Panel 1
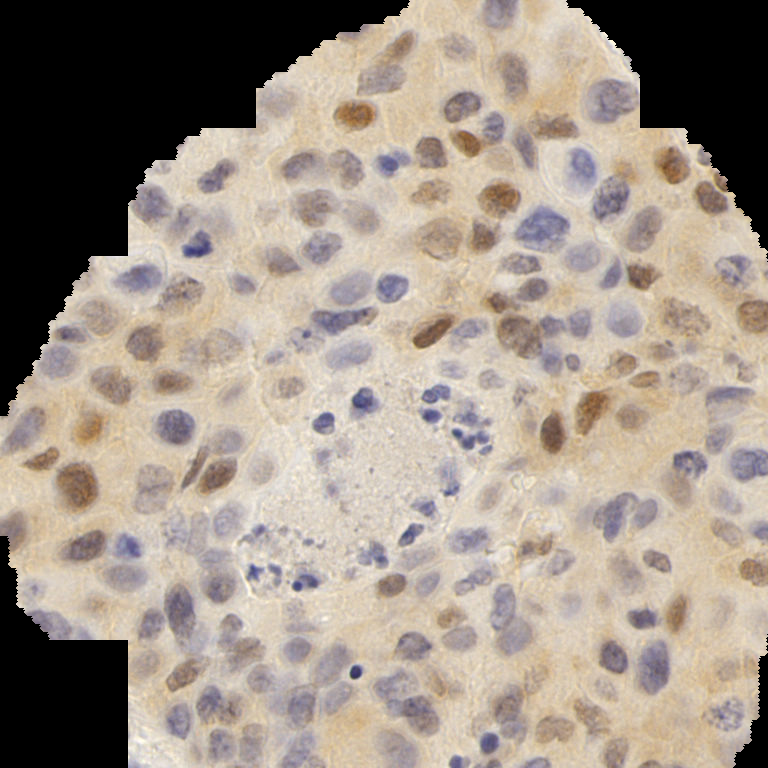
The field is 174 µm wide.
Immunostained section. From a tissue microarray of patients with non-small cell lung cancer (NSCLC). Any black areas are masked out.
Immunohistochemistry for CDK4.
The field consists mainly of tumor cells.
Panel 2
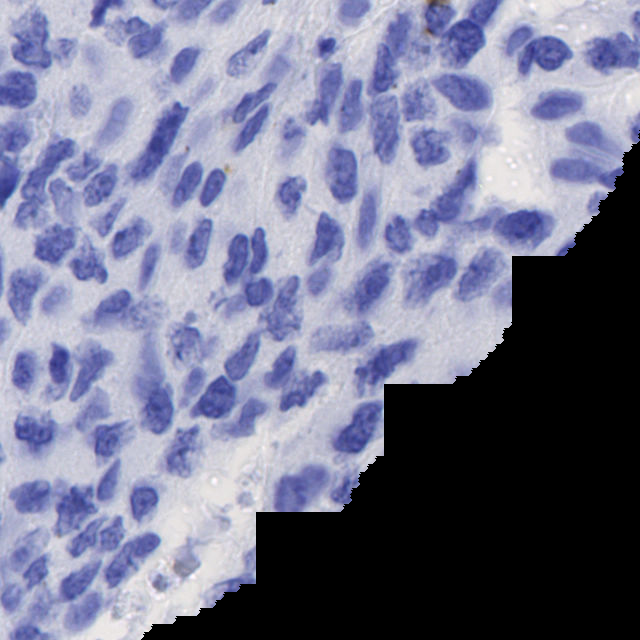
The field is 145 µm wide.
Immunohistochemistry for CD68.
Tumor cells.
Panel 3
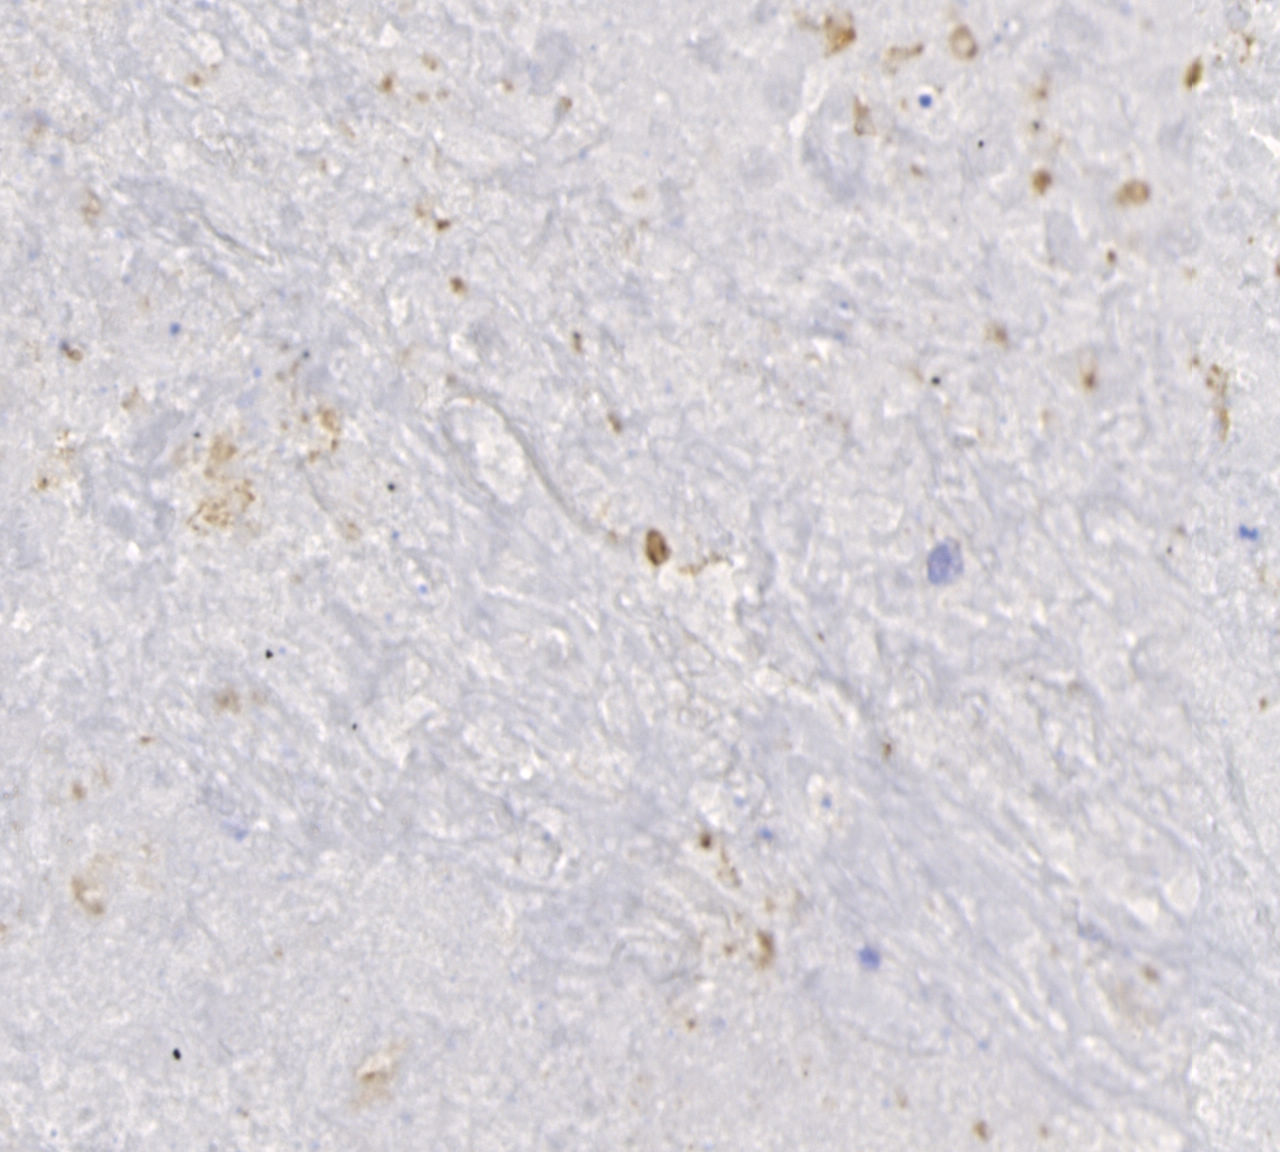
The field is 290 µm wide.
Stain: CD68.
Predominantly necrotic tissue.